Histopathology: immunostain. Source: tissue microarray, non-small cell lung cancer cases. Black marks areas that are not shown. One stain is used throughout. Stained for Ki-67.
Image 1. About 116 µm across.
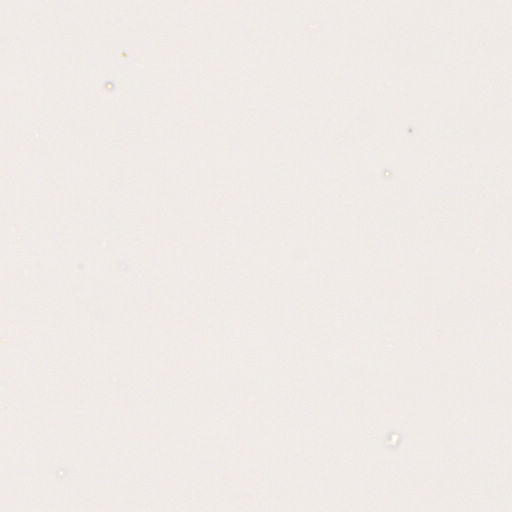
Labeled "background".
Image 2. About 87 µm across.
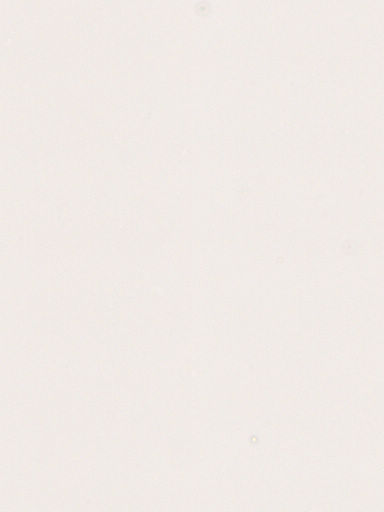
Background.
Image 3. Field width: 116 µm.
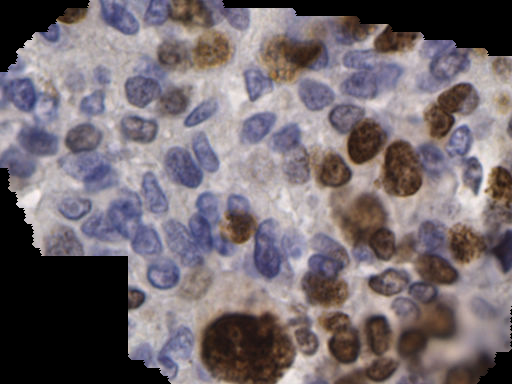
Tumor tissue.